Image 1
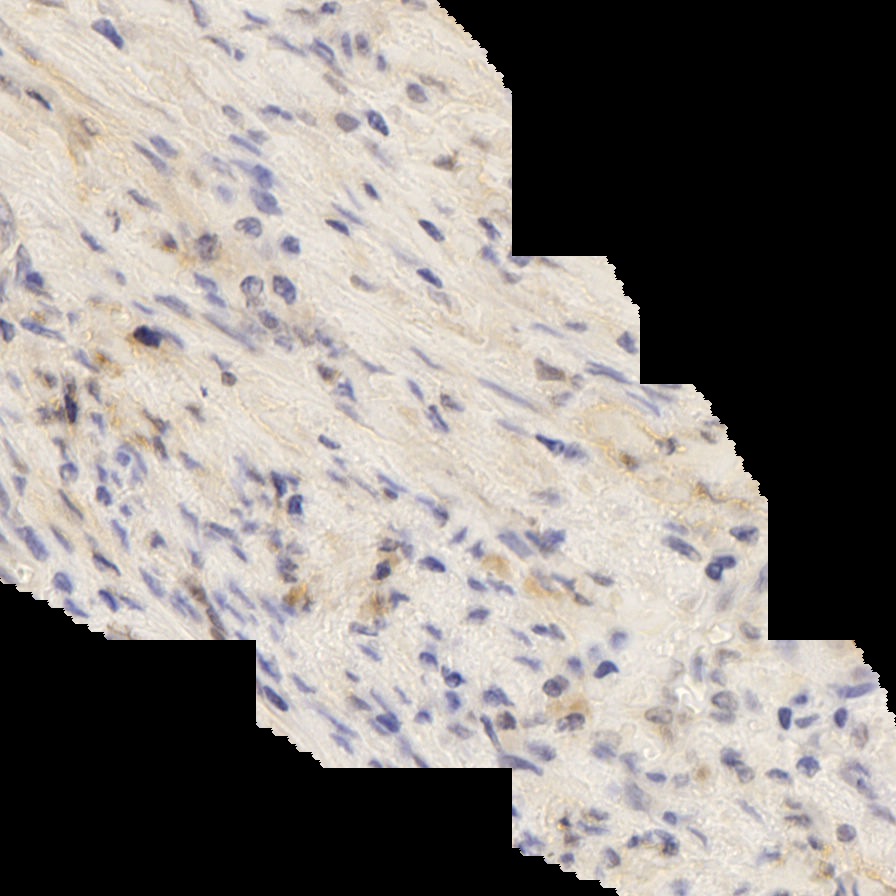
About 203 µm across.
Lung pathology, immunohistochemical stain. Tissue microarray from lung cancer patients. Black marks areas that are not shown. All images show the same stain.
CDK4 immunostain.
Tissue type: stroma.
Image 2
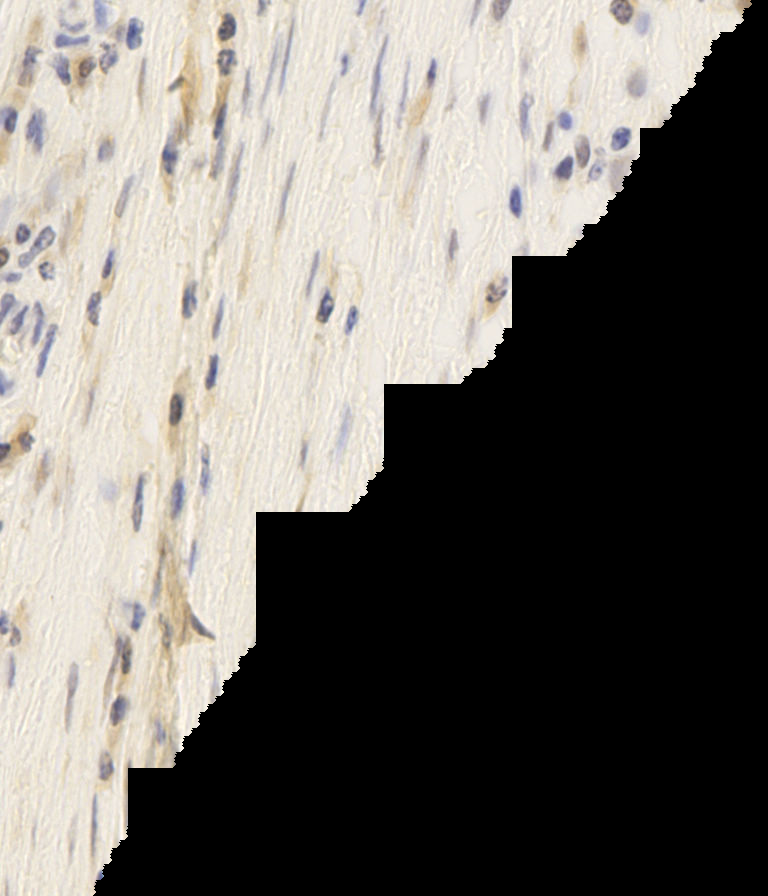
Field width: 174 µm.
This field shows stroma.
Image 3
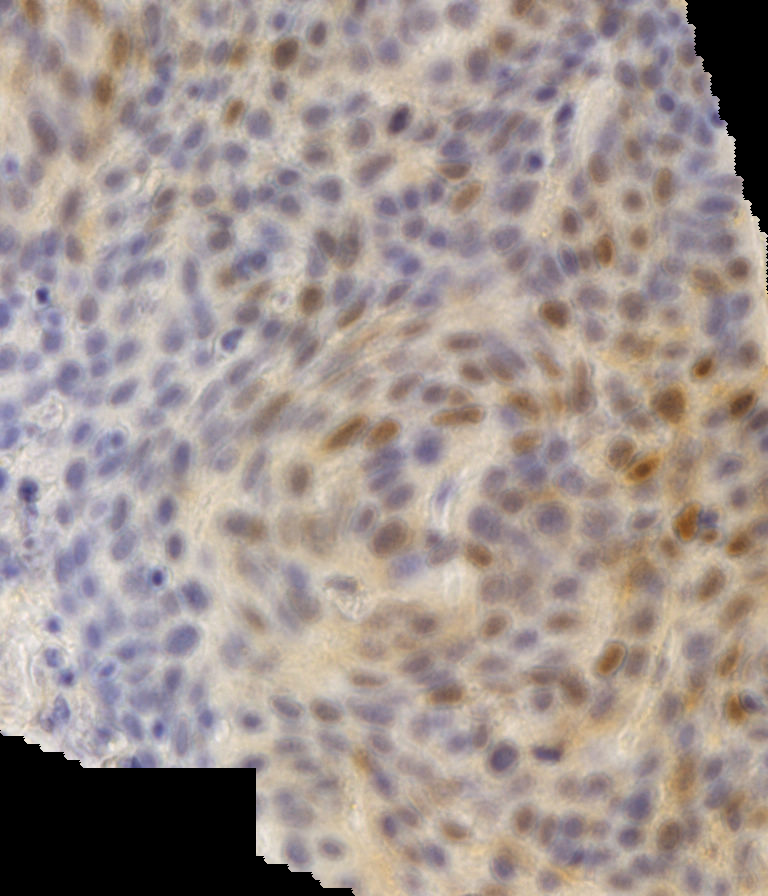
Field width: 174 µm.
The field consists mainly of tumor tissue.